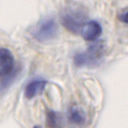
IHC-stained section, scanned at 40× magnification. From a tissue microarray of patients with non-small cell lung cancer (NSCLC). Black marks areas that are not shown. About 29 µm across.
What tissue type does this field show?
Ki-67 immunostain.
Alveoli.